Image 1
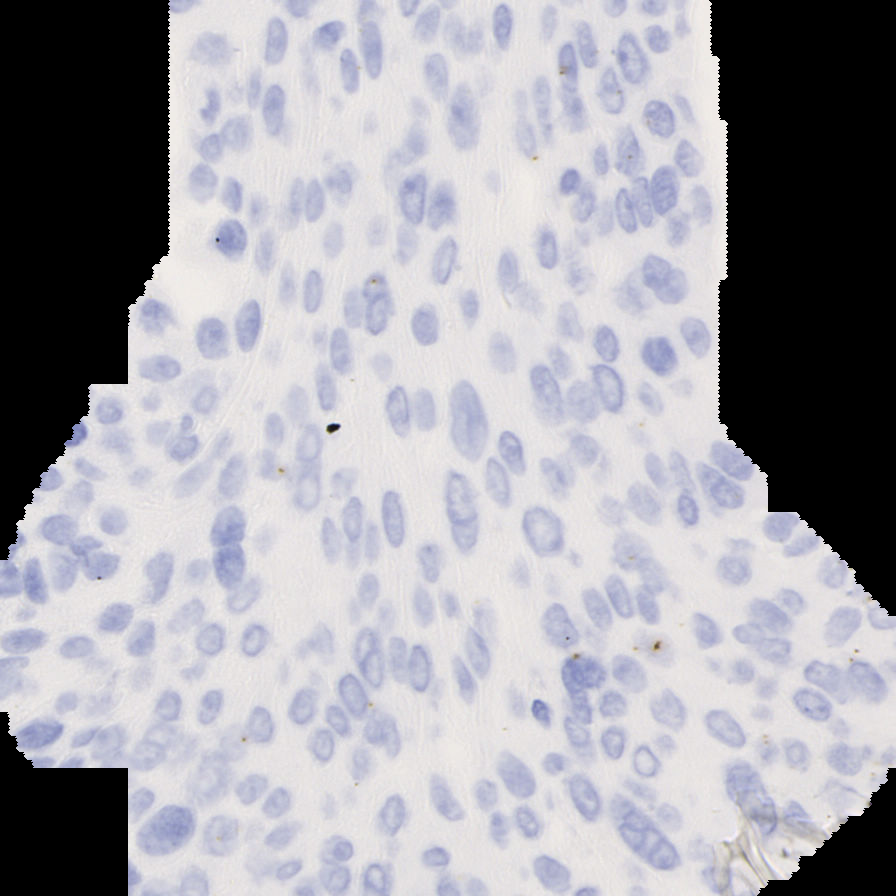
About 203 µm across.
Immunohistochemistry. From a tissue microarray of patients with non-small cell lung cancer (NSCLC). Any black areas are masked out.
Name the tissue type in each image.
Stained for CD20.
Tumor.
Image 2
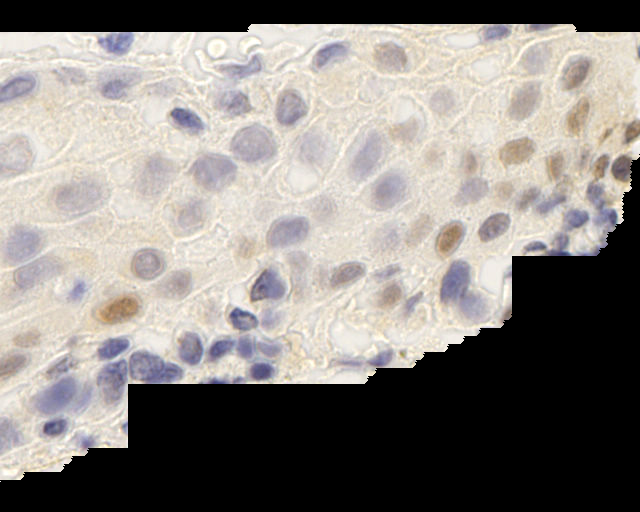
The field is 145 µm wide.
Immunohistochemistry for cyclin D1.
Tumor.
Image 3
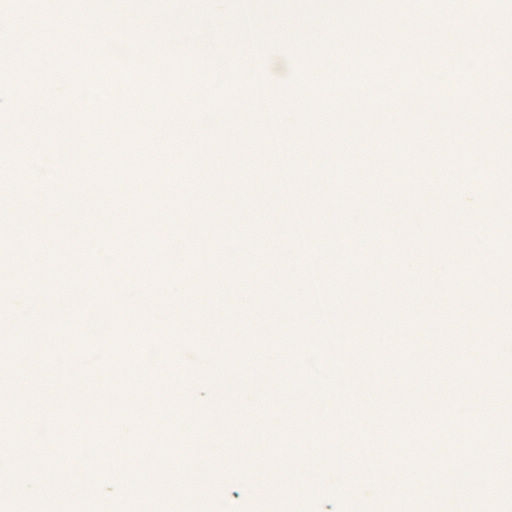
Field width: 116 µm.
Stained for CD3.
Background.